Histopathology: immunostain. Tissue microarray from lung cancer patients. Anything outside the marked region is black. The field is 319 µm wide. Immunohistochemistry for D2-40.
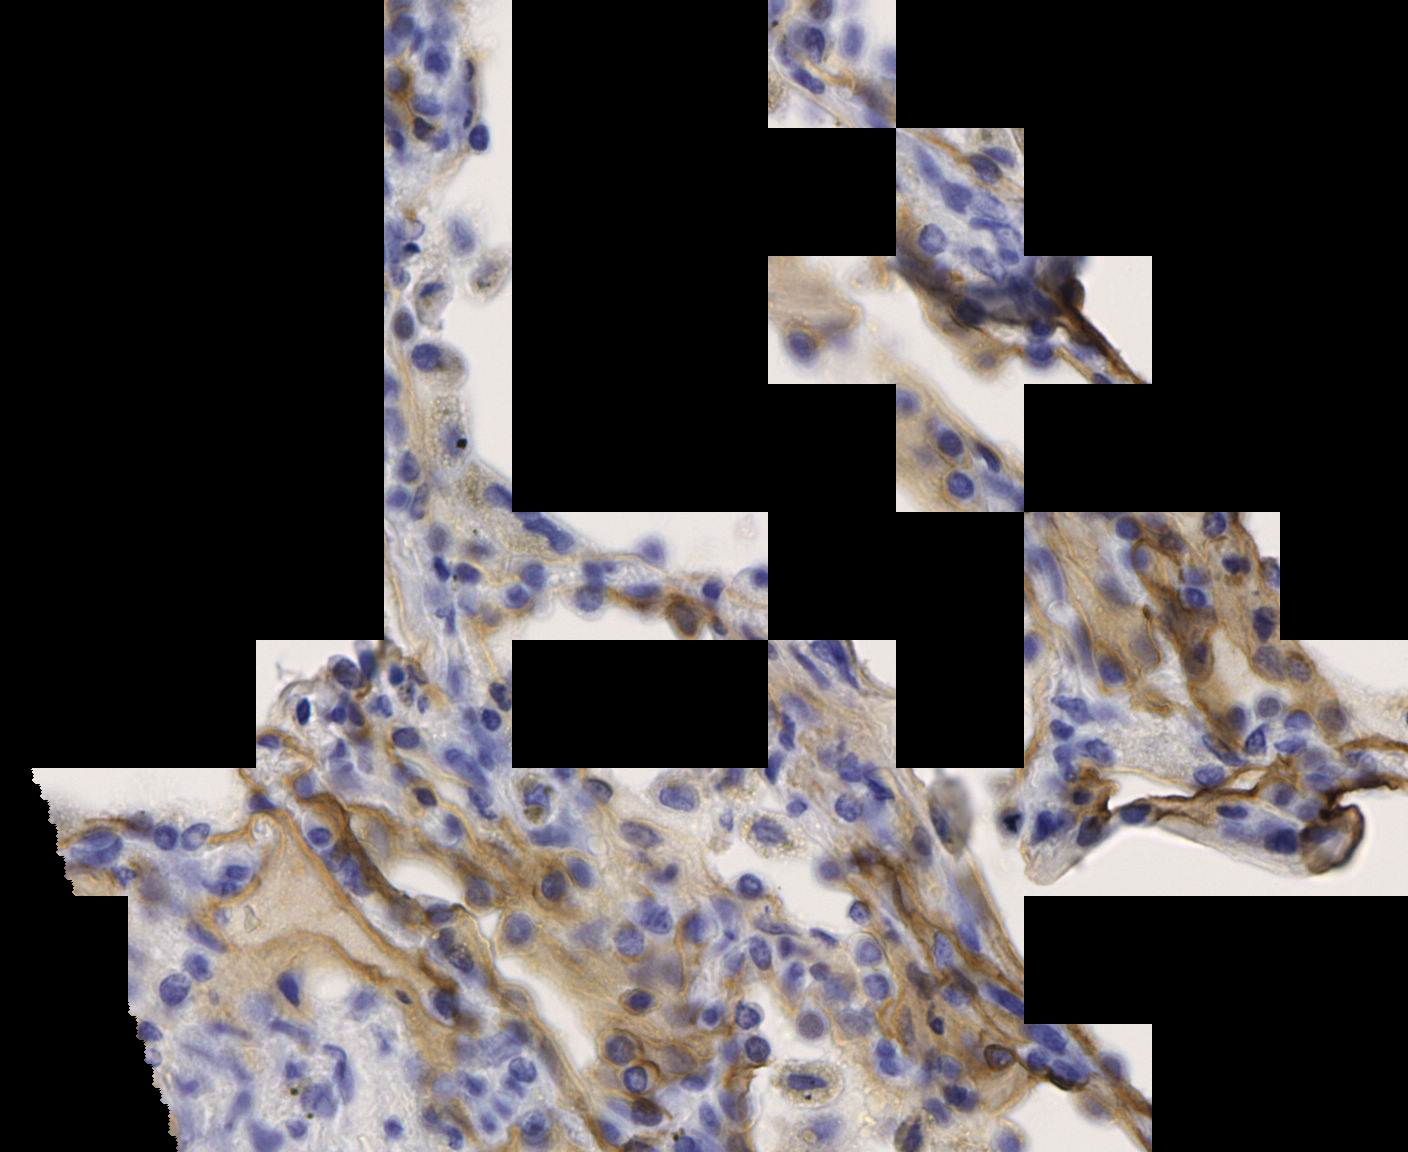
The field consists mainly of alveolar tissue.